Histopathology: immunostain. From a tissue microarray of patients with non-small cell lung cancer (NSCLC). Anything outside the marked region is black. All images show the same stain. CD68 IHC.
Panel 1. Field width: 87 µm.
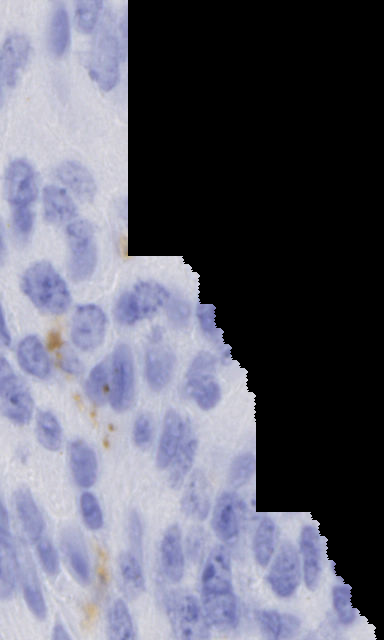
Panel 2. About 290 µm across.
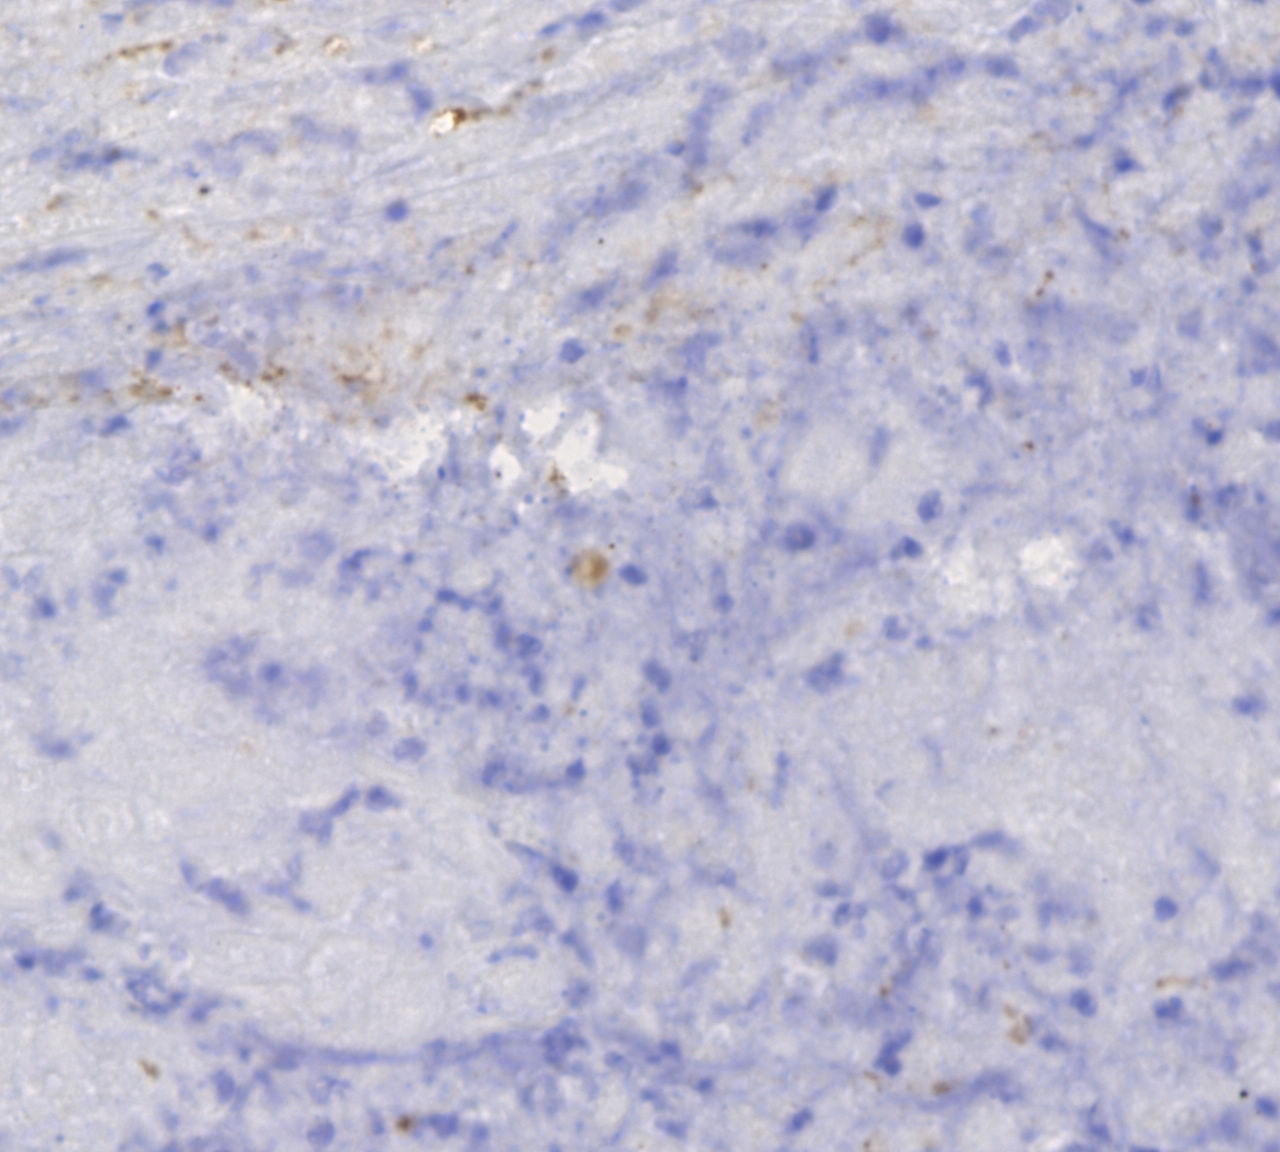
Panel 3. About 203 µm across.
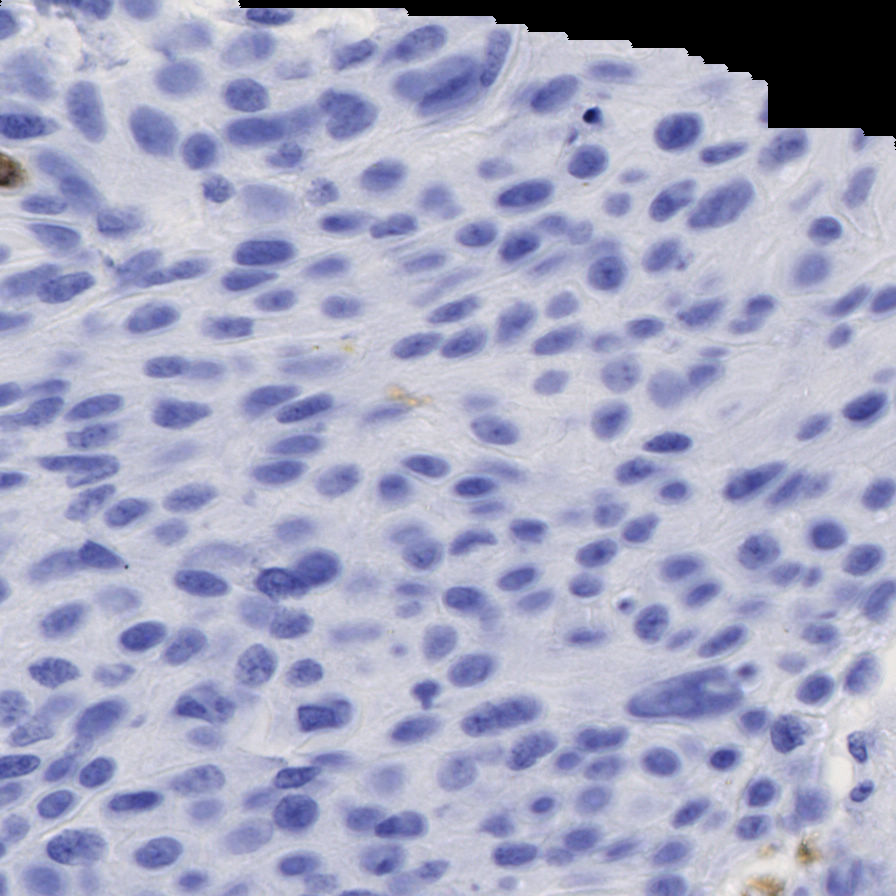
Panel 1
Tissue: tumor
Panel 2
Tissue: necrosis
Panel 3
Tissue: tumor